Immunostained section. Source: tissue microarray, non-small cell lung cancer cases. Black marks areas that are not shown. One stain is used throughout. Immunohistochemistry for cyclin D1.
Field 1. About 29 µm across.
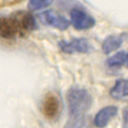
This field shows alveolar tissue.
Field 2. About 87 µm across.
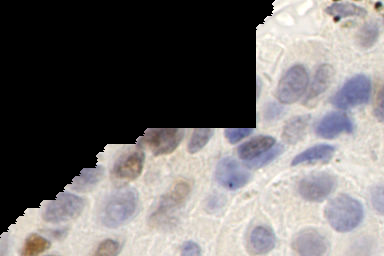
Predominantly tumor.